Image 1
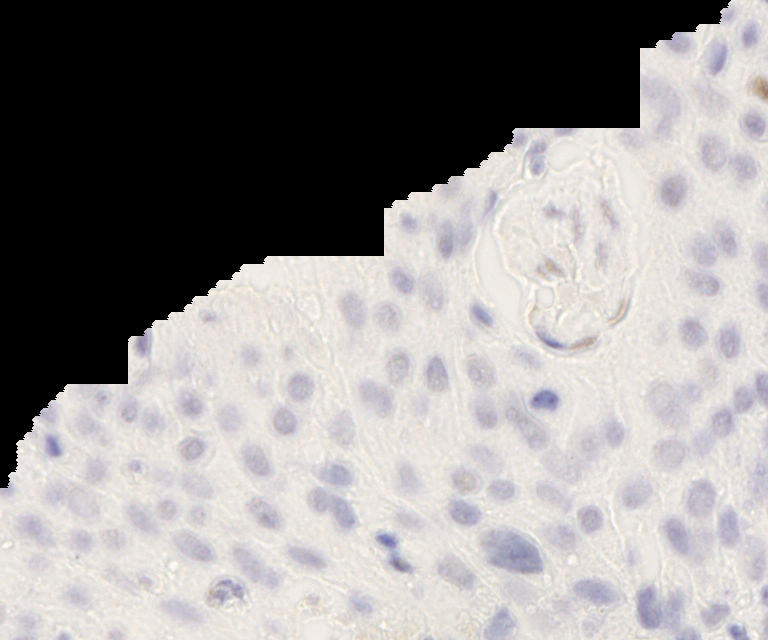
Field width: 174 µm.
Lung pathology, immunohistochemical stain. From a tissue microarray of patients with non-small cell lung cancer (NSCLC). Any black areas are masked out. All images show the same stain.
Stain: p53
Tissue: tumor
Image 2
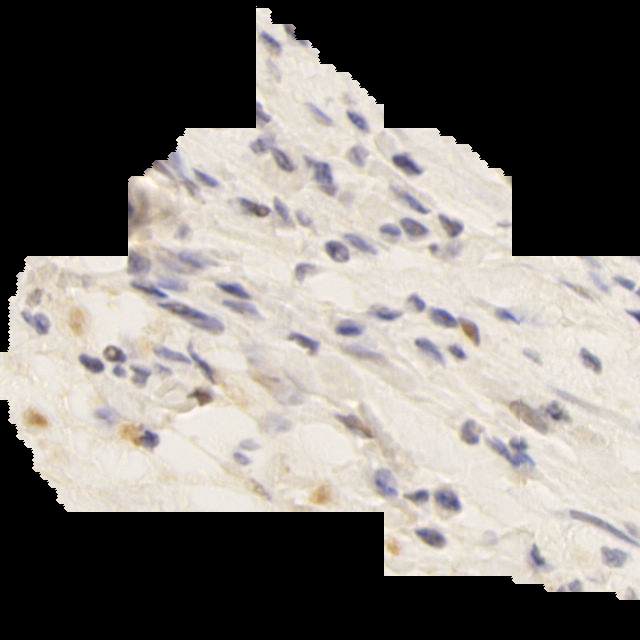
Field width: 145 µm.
Tissue: stroma